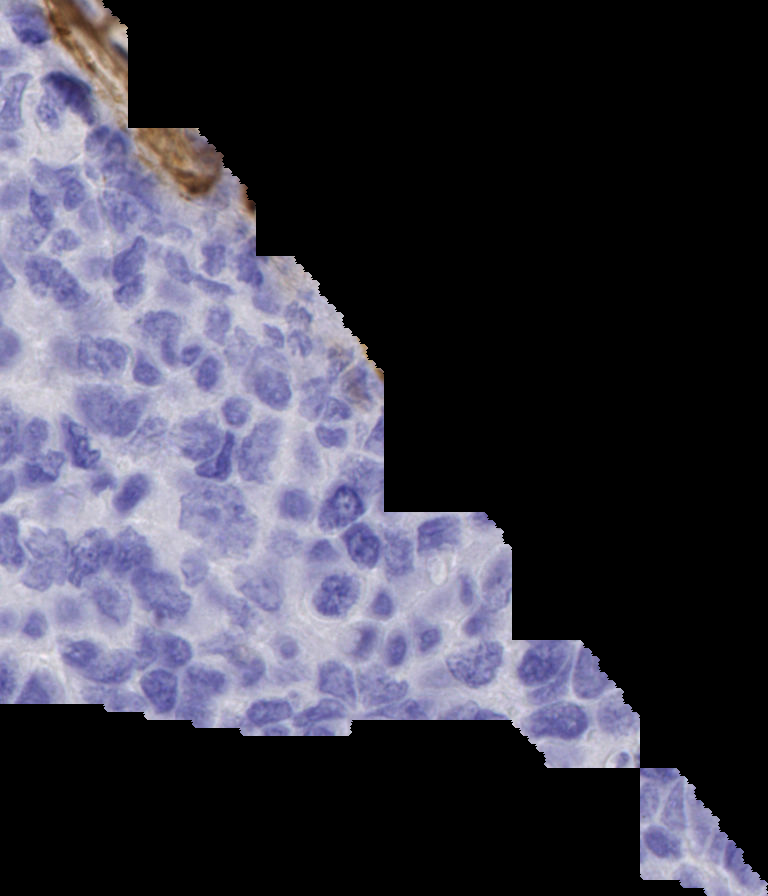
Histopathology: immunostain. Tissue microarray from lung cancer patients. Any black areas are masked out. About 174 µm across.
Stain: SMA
Tissue: tumor